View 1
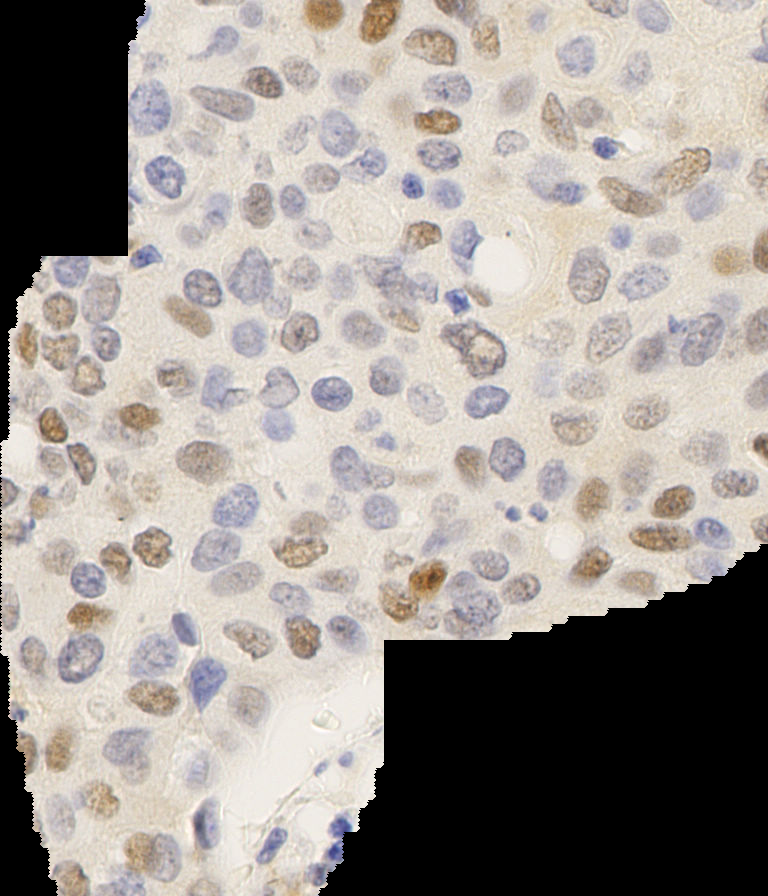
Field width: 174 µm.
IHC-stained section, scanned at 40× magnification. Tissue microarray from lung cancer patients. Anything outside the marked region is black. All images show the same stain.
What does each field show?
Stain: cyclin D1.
Tumor tissue.
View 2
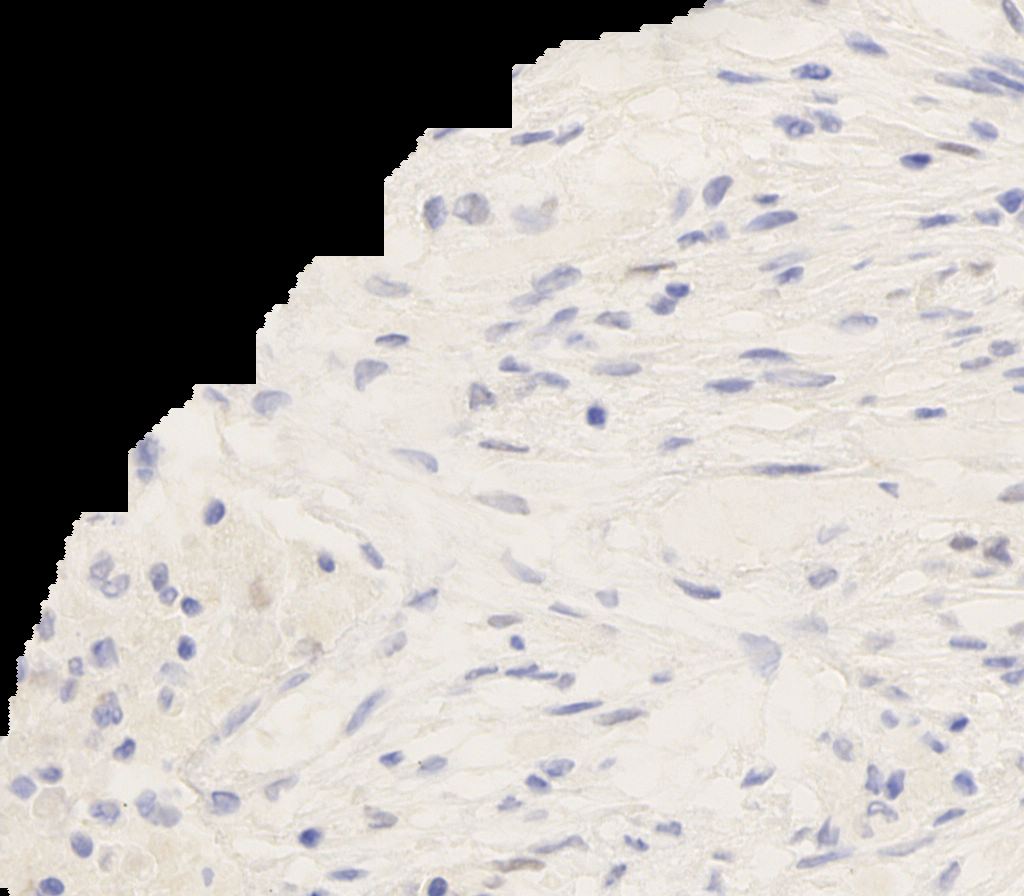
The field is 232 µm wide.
Stromal tissue.